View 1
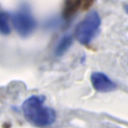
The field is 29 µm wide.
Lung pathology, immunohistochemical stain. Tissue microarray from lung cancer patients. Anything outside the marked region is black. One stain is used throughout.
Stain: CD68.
This field shows alveolar tissue.
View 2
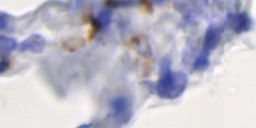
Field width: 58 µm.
Alveolar tissue.